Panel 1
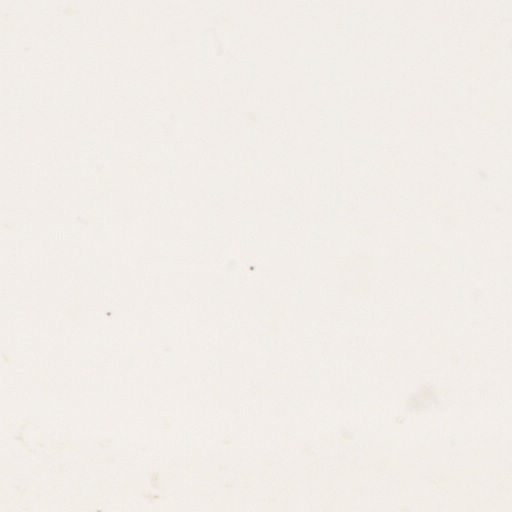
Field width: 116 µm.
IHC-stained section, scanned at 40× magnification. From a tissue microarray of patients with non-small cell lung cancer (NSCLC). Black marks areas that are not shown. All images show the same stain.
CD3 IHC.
Tissue type: background.
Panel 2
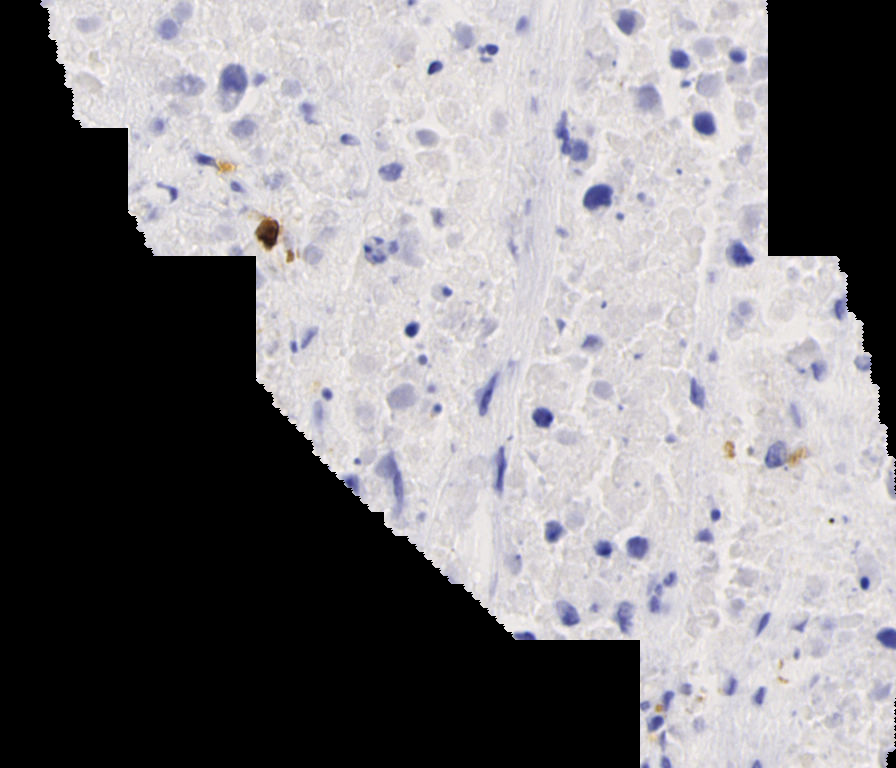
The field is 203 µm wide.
The region was marked as necrosis.
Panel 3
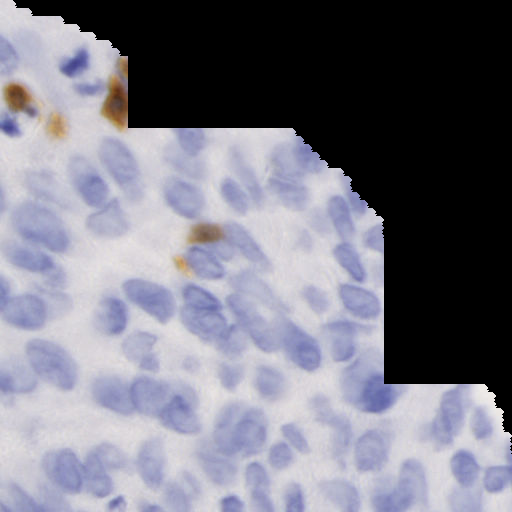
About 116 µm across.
Predominantly tumor.
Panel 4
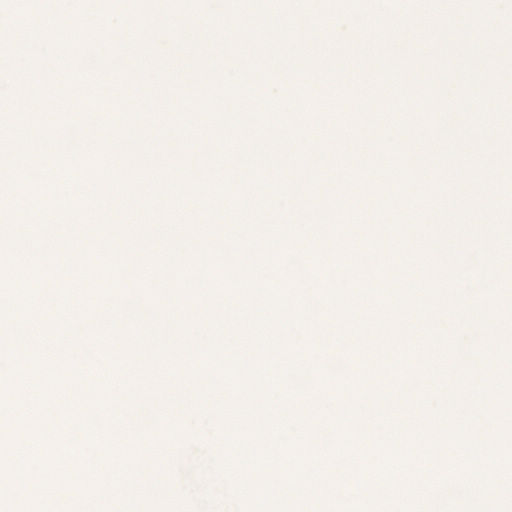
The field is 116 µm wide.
Tissue type: background.
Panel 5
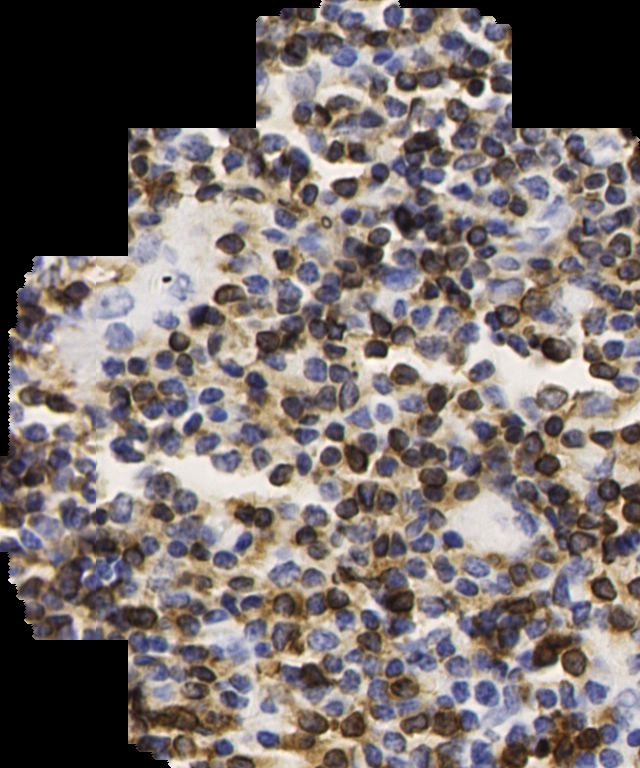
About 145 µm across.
This field shows immune cells.
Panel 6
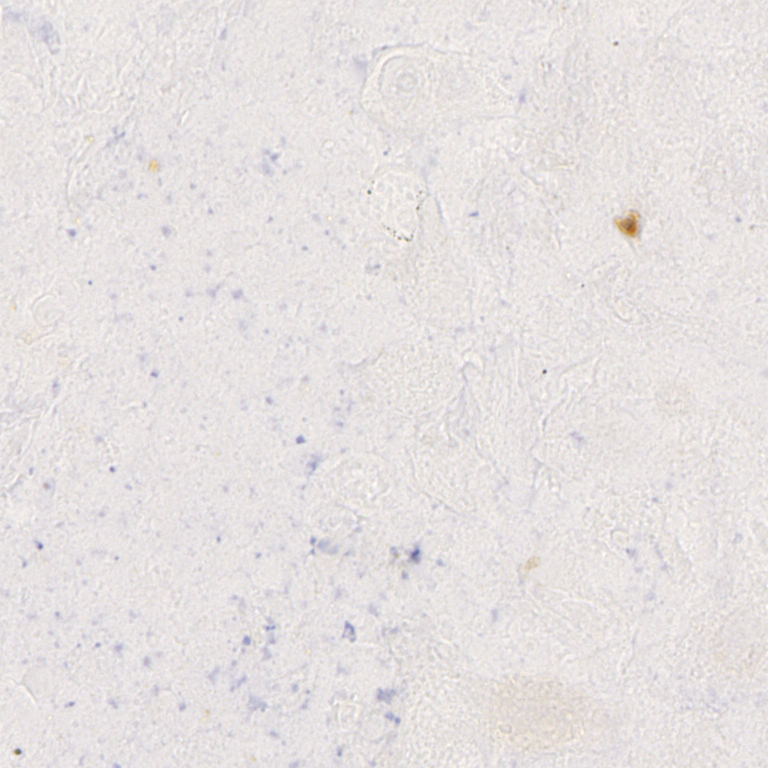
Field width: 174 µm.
The region was marked as necrosis.